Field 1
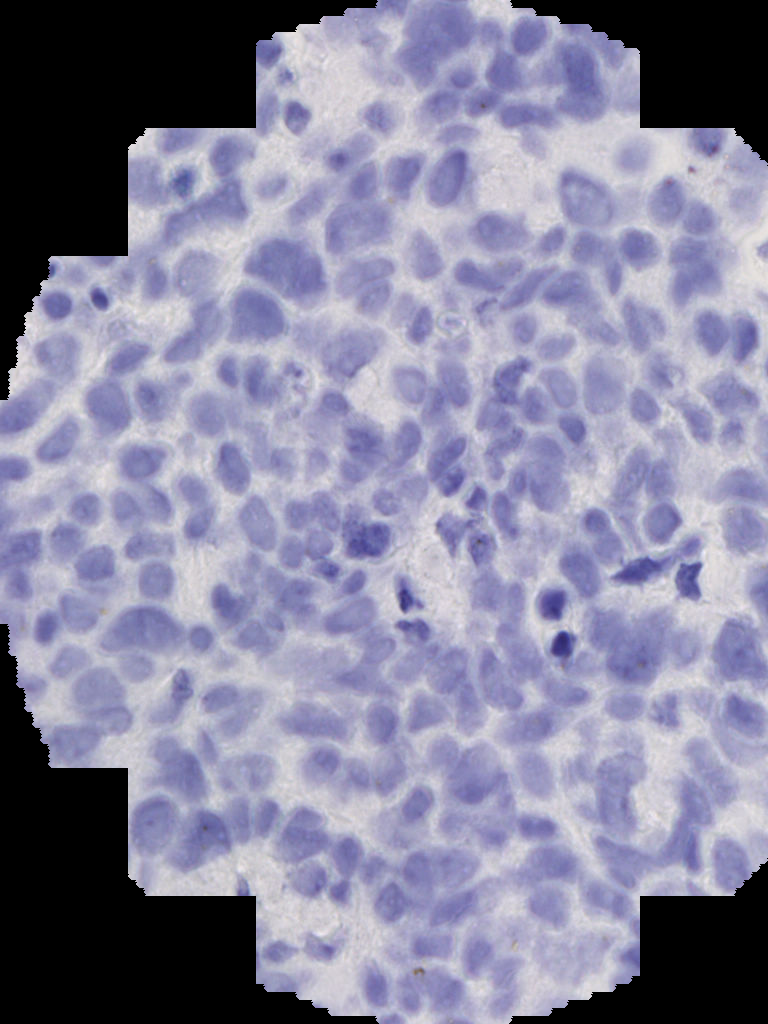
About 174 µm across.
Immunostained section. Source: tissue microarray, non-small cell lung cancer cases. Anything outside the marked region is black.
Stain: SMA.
Predominantly tumor cells.
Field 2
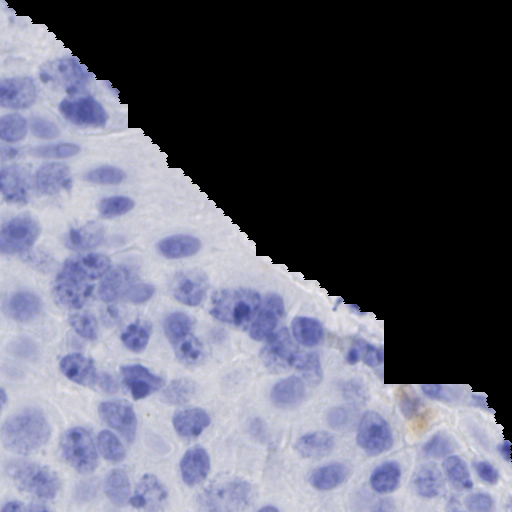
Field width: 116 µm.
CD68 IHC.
The region was marked as tumor cells.
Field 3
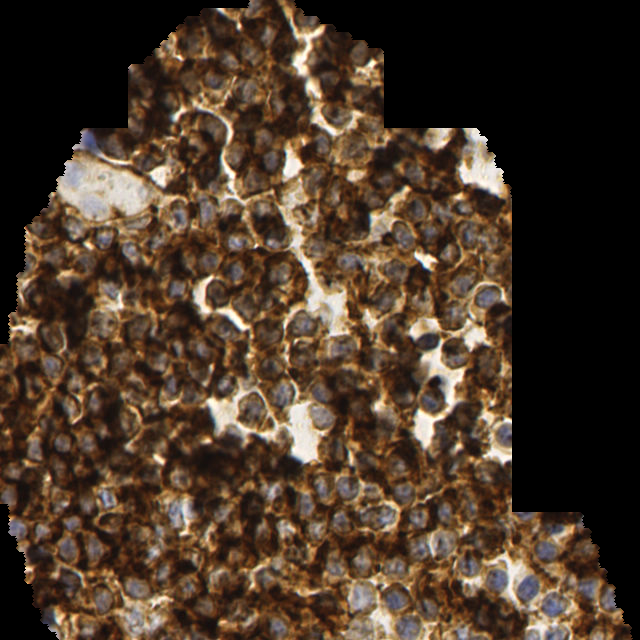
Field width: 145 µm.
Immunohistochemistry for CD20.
Tissue type: immune cells.
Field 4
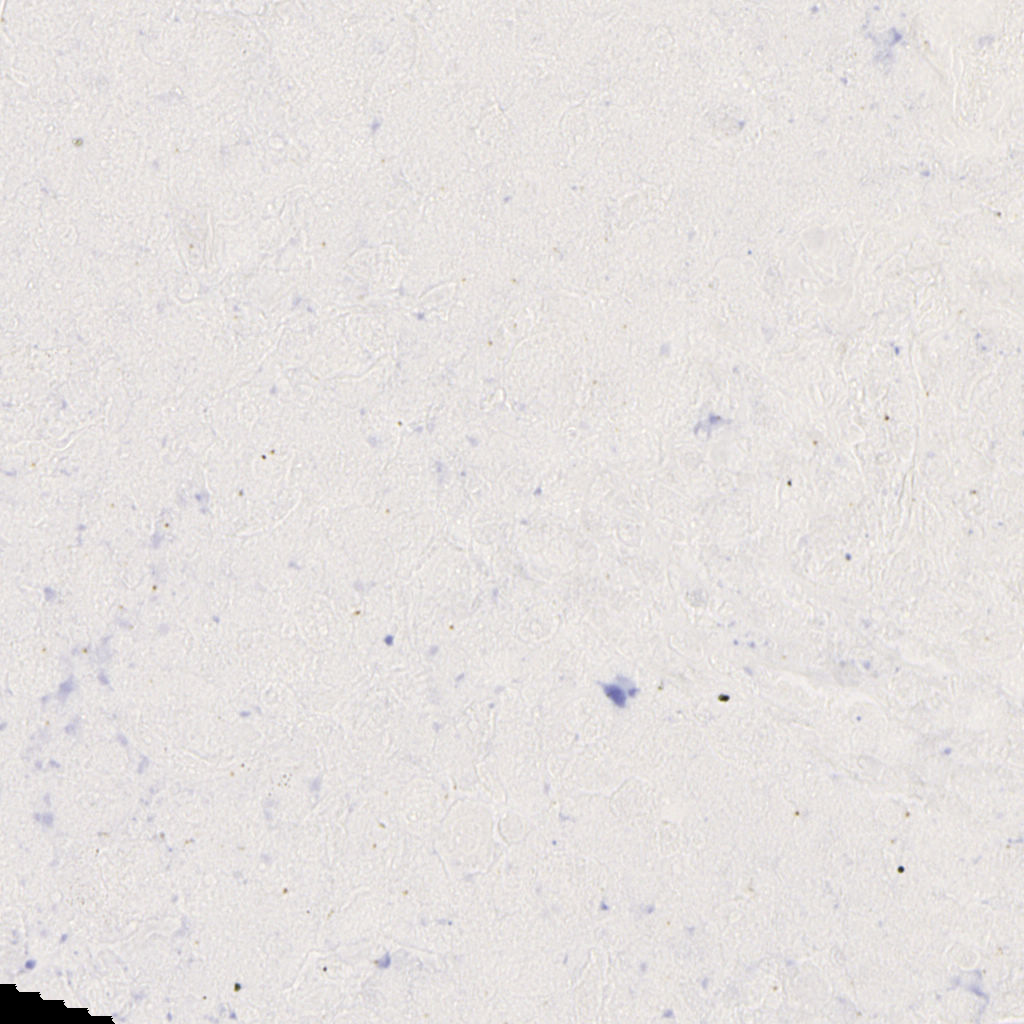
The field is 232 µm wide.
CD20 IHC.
This field shows necrotic tissue.